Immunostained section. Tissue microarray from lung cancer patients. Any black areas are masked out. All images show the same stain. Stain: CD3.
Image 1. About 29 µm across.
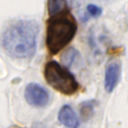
This field shows alveoli.
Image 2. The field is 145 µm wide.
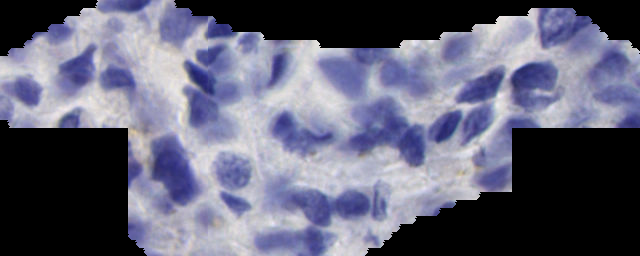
This field shows tumor.
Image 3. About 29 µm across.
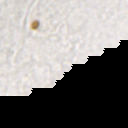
This field shows necrosis.